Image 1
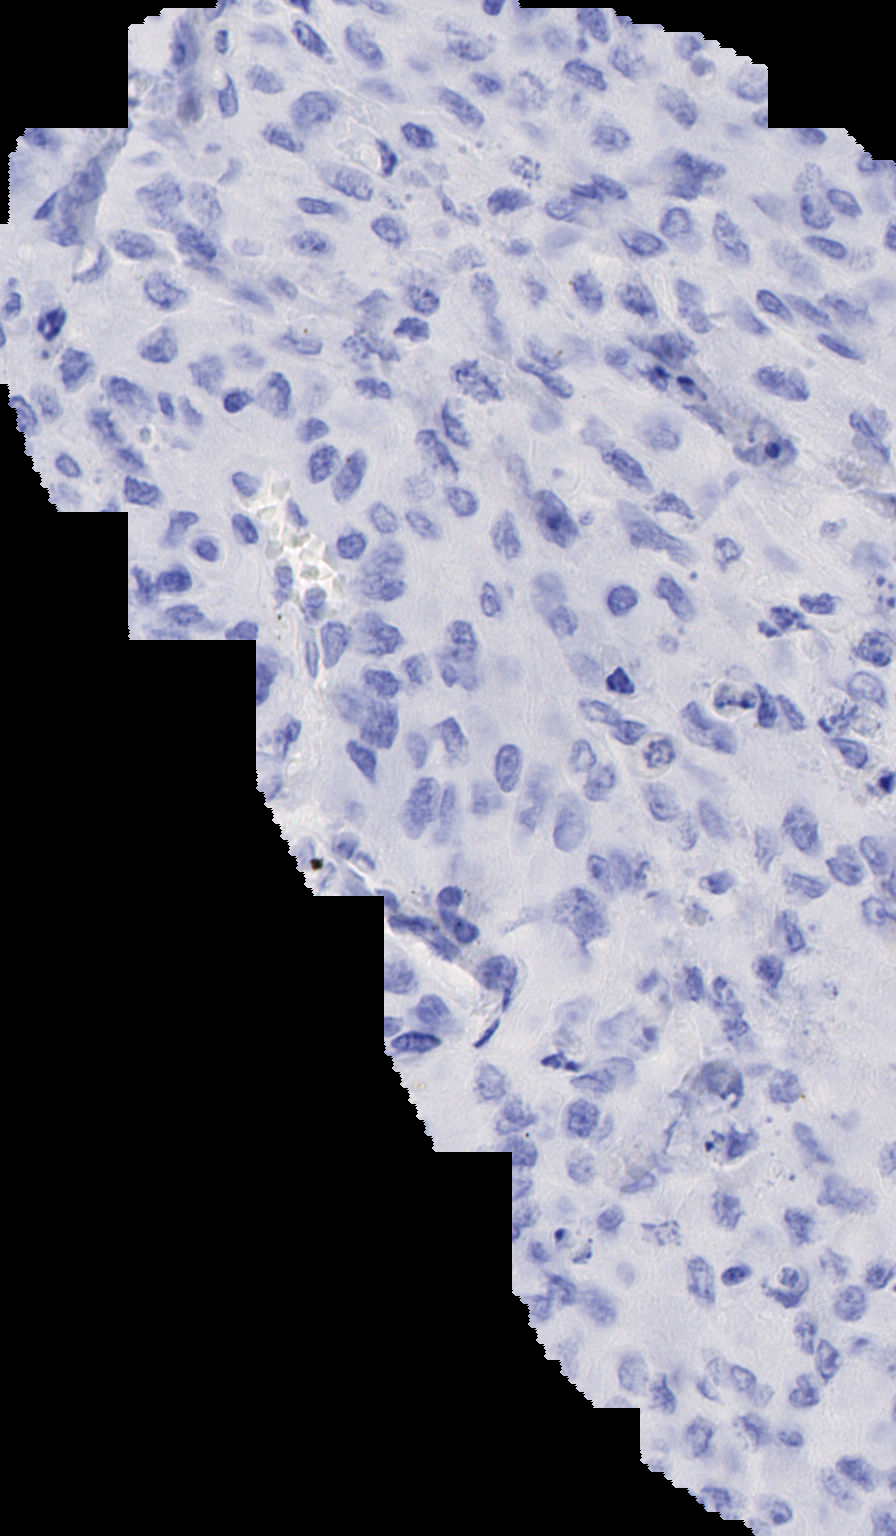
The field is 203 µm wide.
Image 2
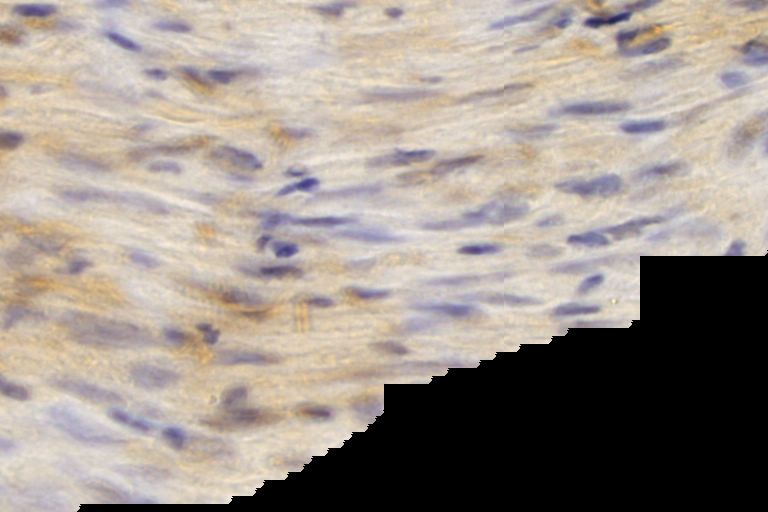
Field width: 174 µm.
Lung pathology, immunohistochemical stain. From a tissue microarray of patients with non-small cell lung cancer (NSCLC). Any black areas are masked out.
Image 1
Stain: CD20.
Tumor.
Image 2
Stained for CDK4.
Predominantly stroma.